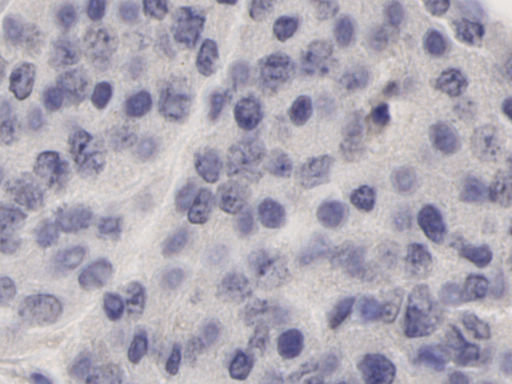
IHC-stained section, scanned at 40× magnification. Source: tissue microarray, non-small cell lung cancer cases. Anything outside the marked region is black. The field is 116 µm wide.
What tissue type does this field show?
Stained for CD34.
Tumor.